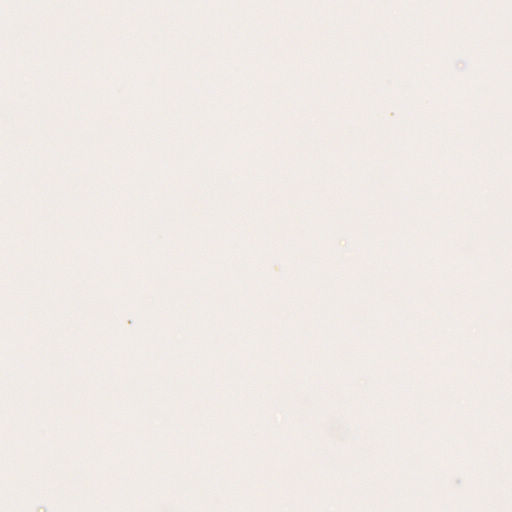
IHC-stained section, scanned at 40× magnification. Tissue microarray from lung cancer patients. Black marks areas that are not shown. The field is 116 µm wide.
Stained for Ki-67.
Tissue type: background.